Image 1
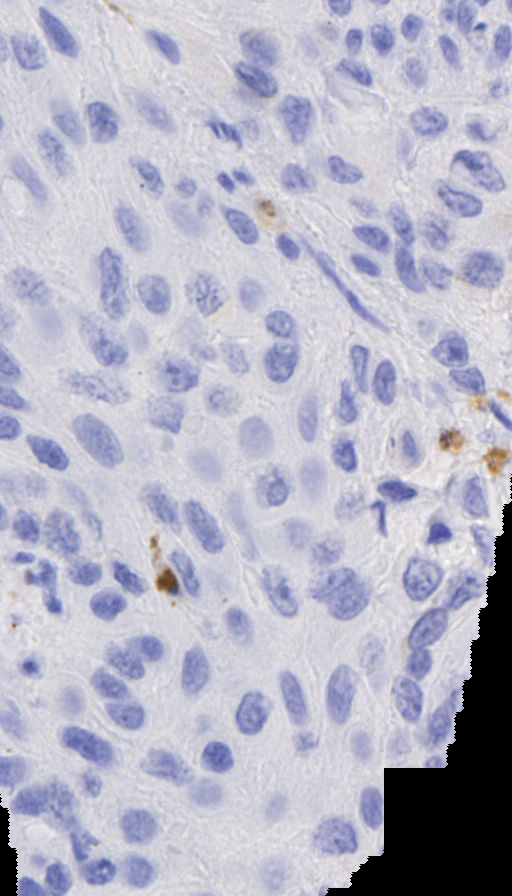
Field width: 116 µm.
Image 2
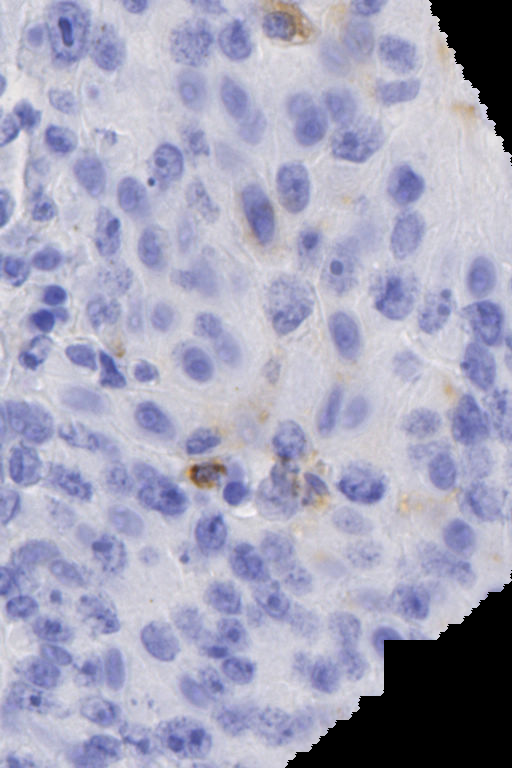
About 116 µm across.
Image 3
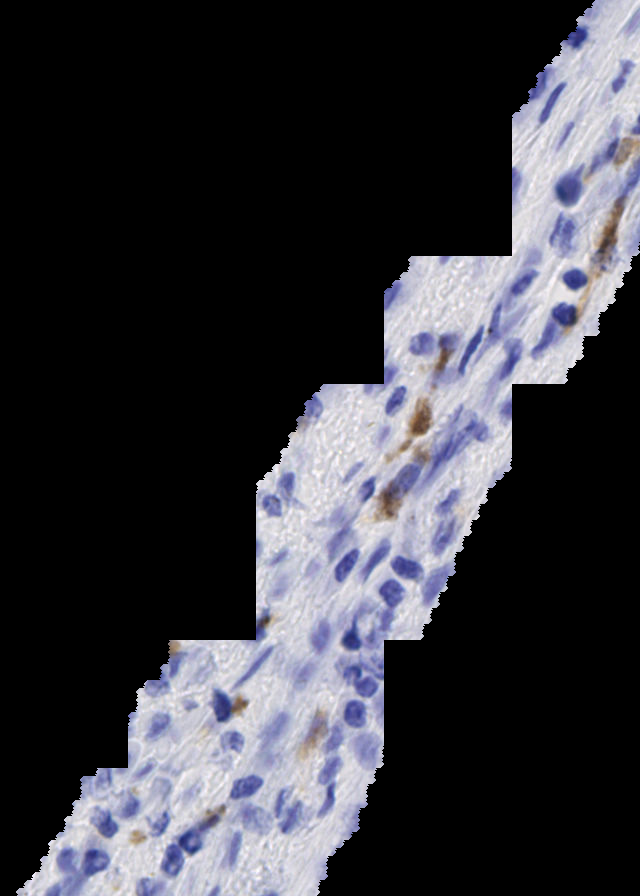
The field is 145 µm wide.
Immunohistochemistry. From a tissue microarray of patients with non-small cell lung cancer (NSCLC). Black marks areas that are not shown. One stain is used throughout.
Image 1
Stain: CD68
Tissue: tumor
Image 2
Tissue: tumor
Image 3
Tissue: stroma